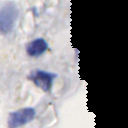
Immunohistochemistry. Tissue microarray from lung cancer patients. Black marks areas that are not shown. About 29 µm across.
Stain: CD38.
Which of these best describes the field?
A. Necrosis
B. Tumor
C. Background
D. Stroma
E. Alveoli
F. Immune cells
E. Alveoli